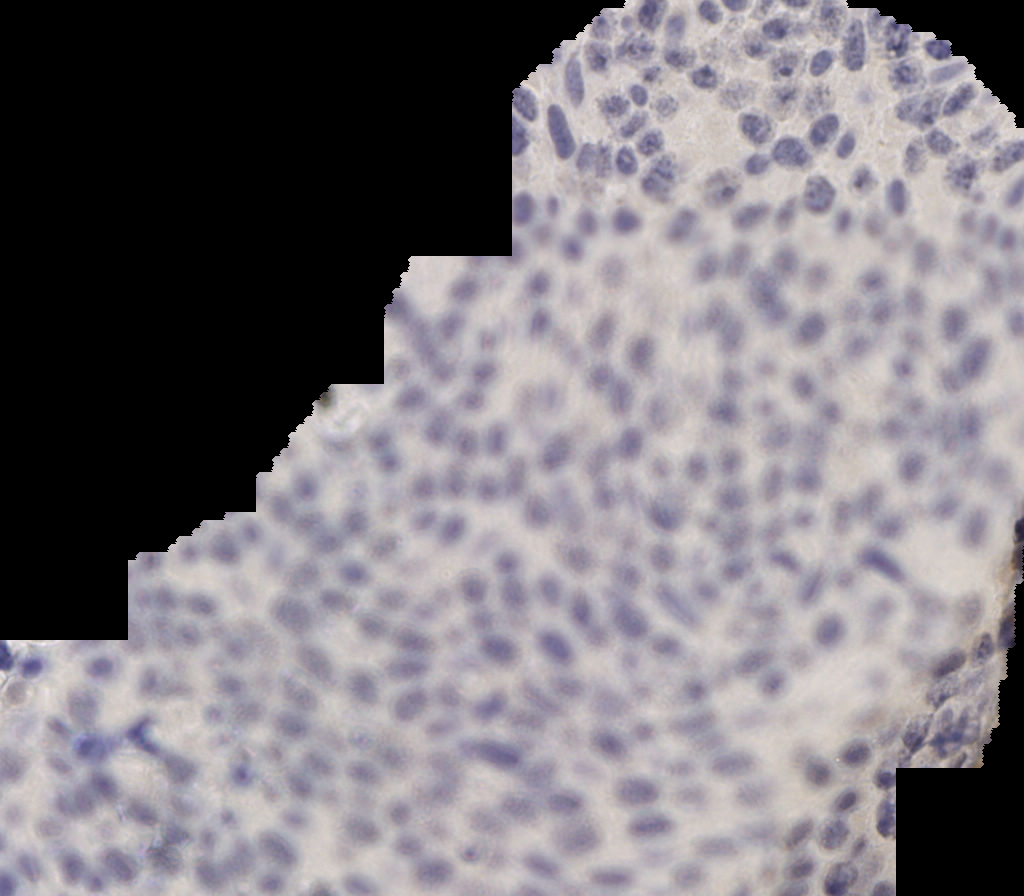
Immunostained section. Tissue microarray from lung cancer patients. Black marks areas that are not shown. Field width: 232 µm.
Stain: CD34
Tissue: tumor